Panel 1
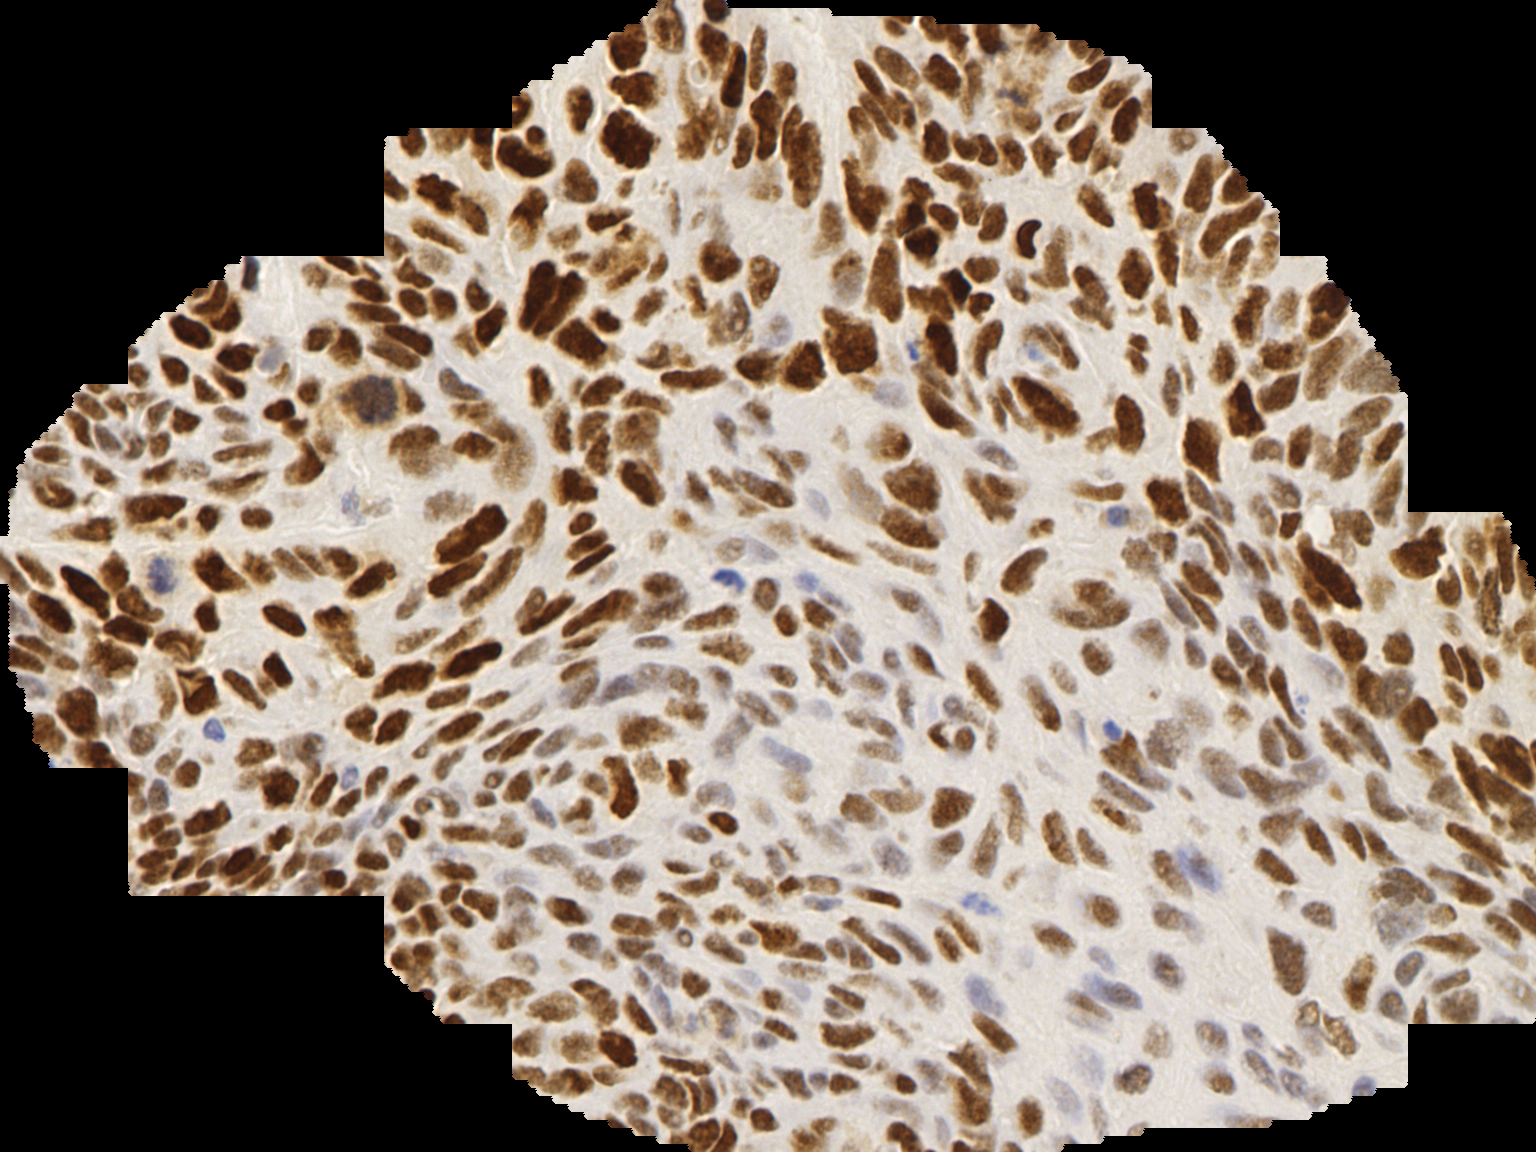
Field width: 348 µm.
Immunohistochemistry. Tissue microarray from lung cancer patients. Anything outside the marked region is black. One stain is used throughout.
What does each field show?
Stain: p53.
Tumor tissue.
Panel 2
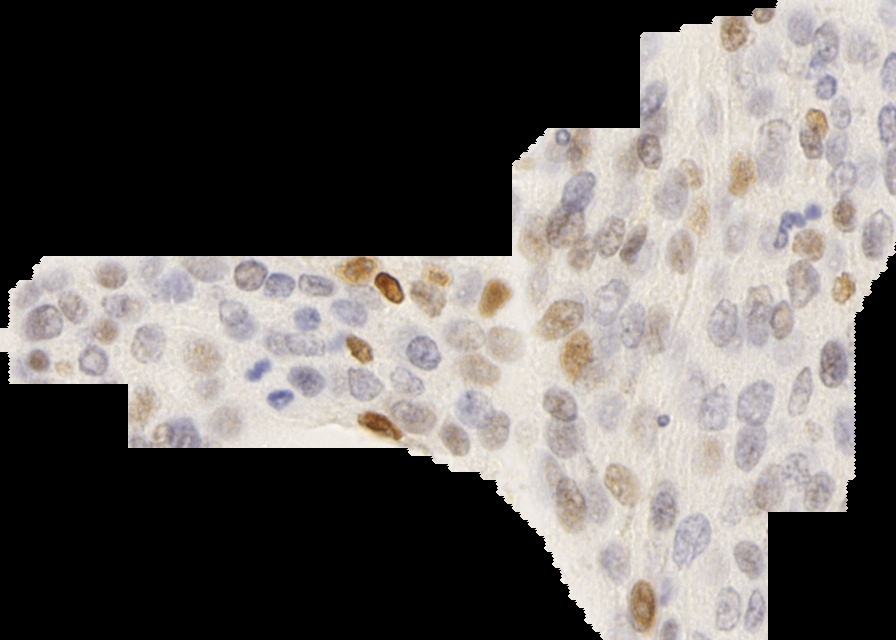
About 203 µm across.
Tumor tissue.